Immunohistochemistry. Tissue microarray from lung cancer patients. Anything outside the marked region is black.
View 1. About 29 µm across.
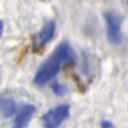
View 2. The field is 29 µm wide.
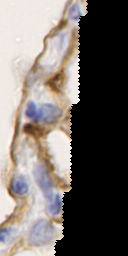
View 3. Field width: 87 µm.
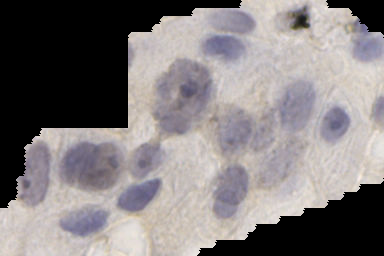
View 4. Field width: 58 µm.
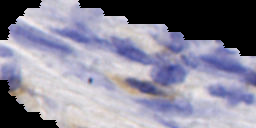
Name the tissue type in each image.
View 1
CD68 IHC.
Alveoli.
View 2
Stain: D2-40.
Alveoli.
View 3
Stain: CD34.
Tumor tissue.
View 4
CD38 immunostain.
Stromal tissue.